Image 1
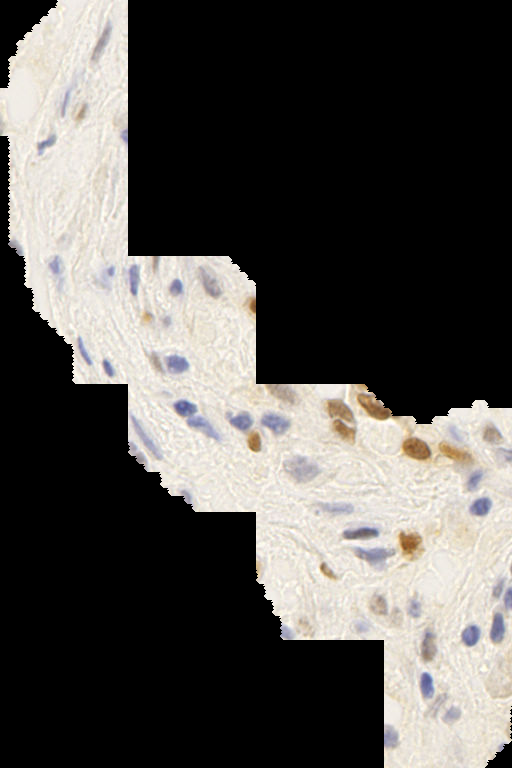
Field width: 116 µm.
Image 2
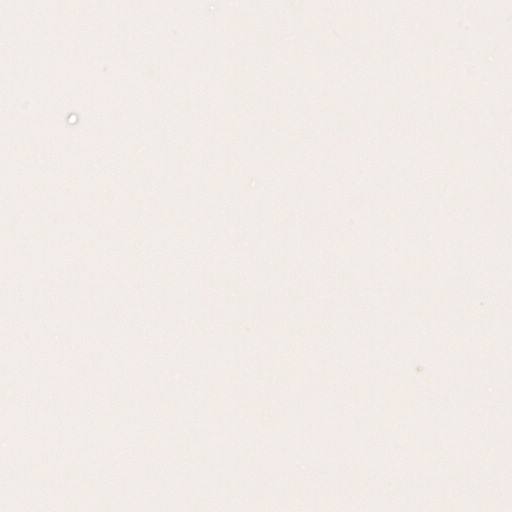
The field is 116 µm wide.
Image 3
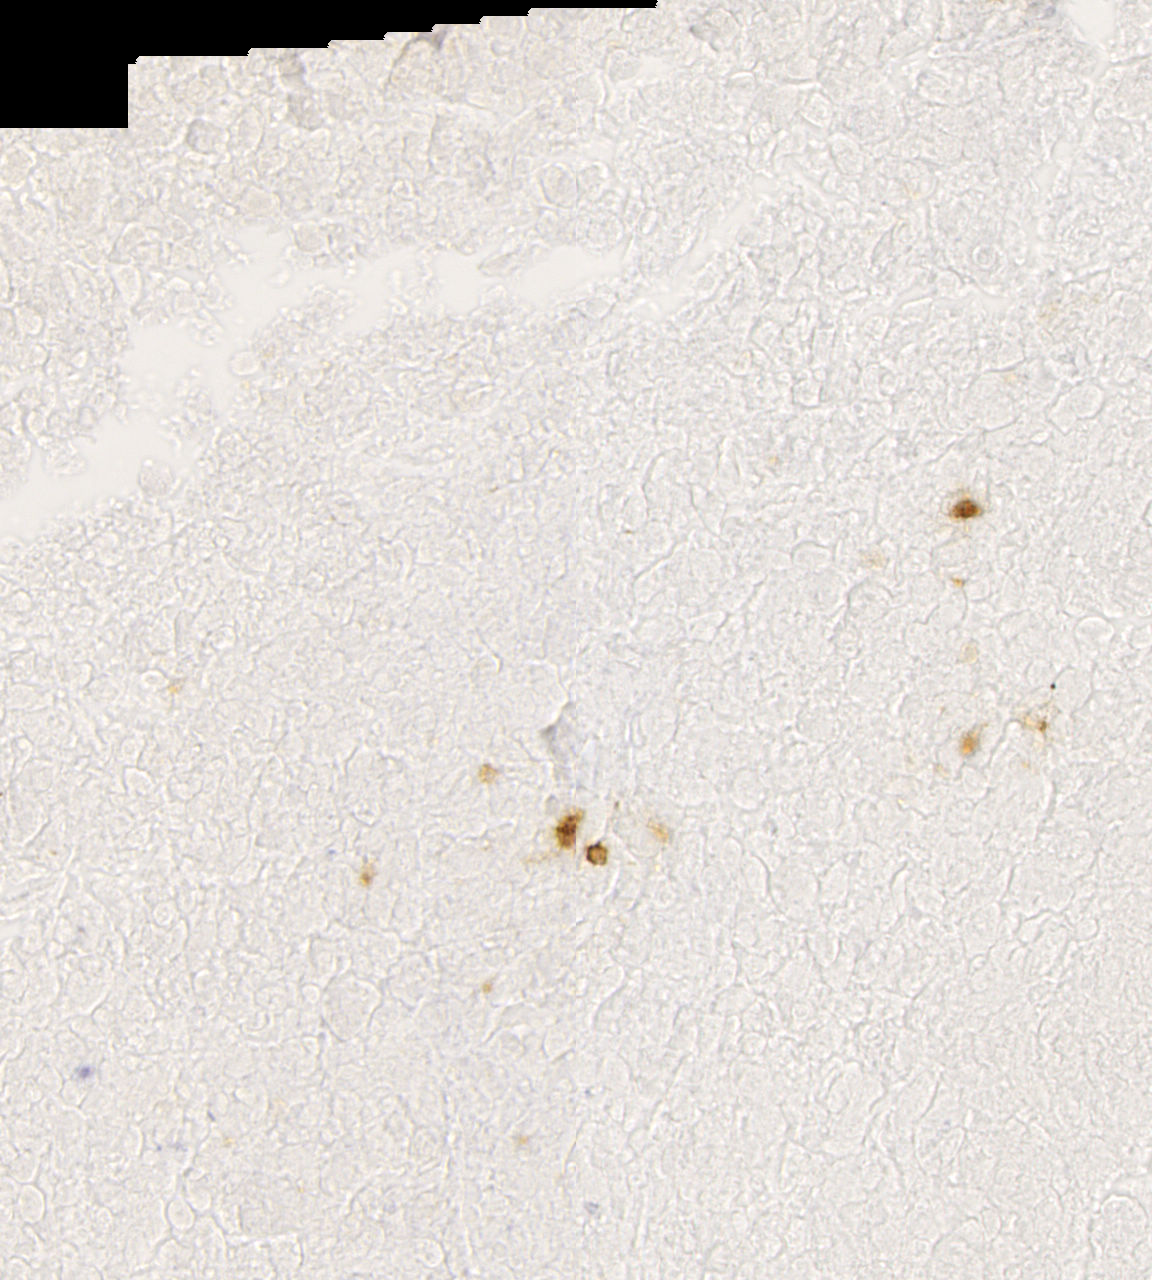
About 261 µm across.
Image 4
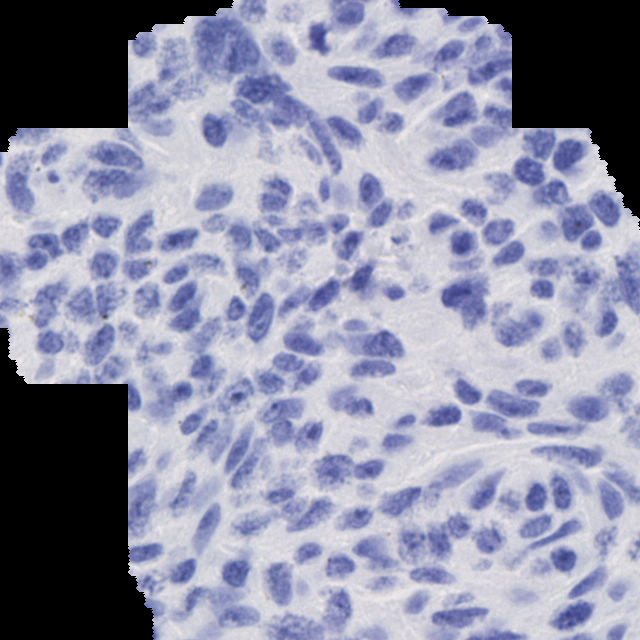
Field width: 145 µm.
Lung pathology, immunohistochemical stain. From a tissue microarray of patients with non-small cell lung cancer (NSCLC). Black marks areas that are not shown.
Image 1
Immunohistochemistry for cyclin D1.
{"tissue": "stroma"}
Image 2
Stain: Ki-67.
{"tissue": "background"}
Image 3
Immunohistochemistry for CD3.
{"tissue": "necrosis"}
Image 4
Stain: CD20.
{"tissue": "tumor"}